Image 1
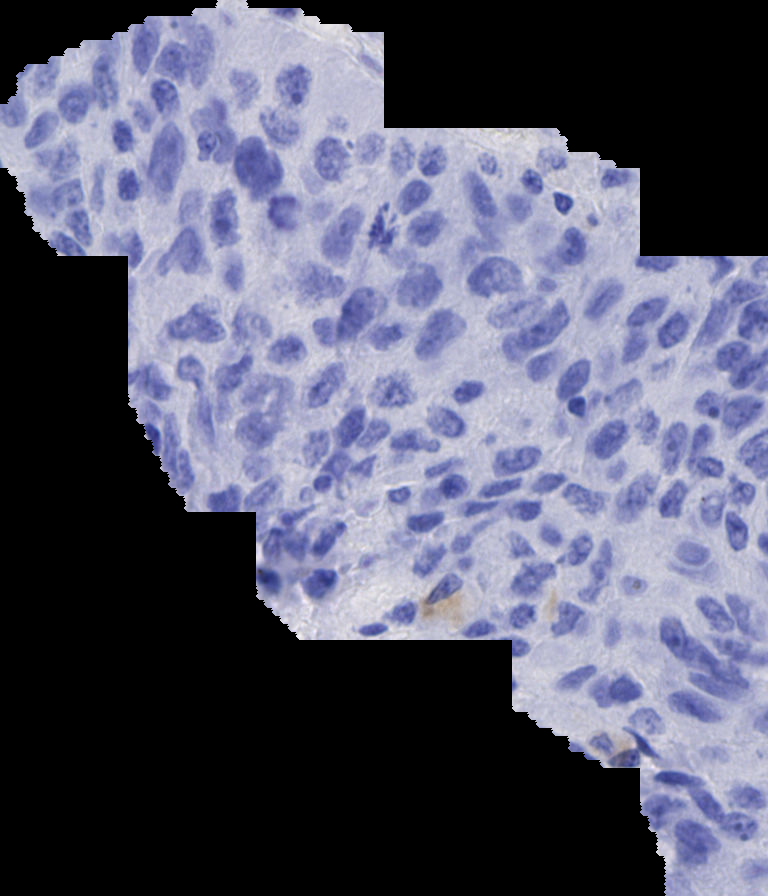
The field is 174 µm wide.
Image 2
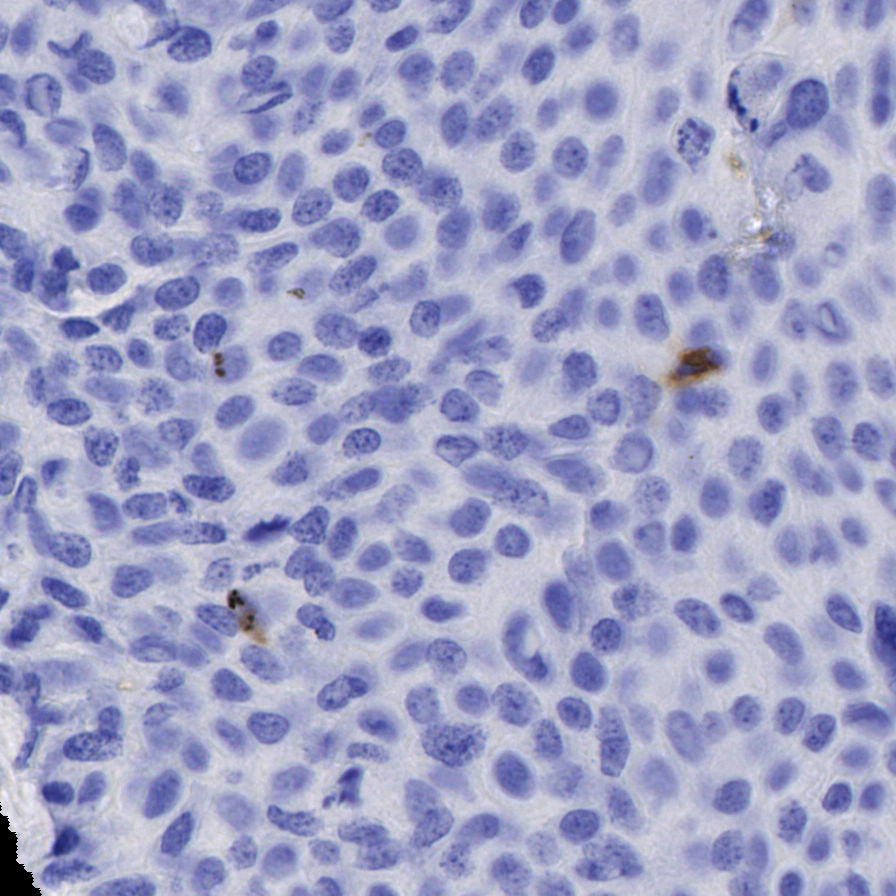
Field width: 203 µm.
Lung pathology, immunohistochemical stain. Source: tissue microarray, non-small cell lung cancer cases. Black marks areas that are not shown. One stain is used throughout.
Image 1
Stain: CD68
Tissue: tumor
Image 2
Tissue: tumor